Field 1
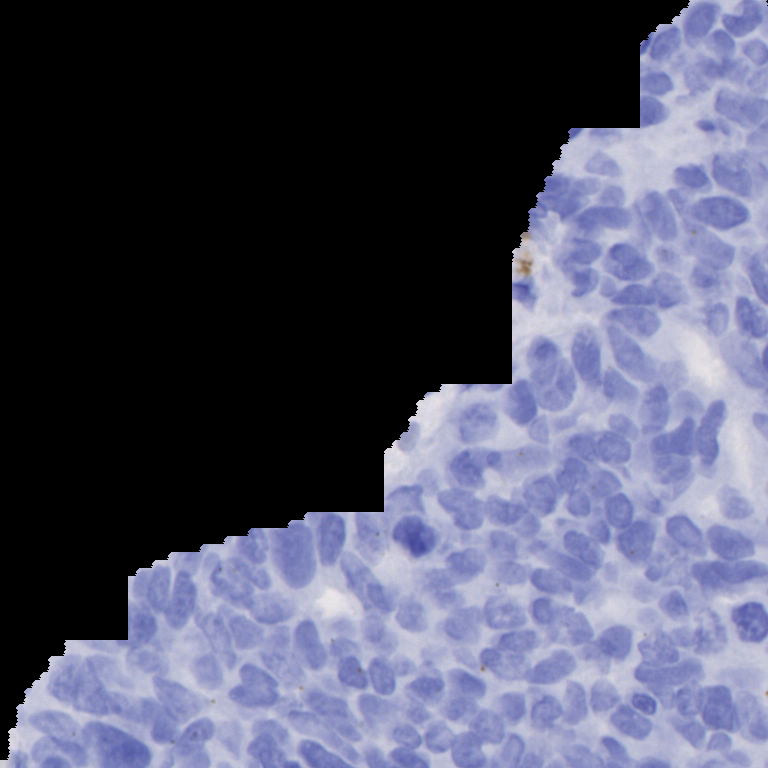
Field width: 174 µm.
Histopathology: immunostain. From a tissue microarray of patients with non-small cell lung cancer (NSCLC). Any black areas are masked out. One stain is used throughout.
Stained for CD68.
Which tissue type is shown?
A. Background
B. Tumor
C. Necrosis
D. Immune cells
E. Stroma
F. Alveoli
B. Tumor
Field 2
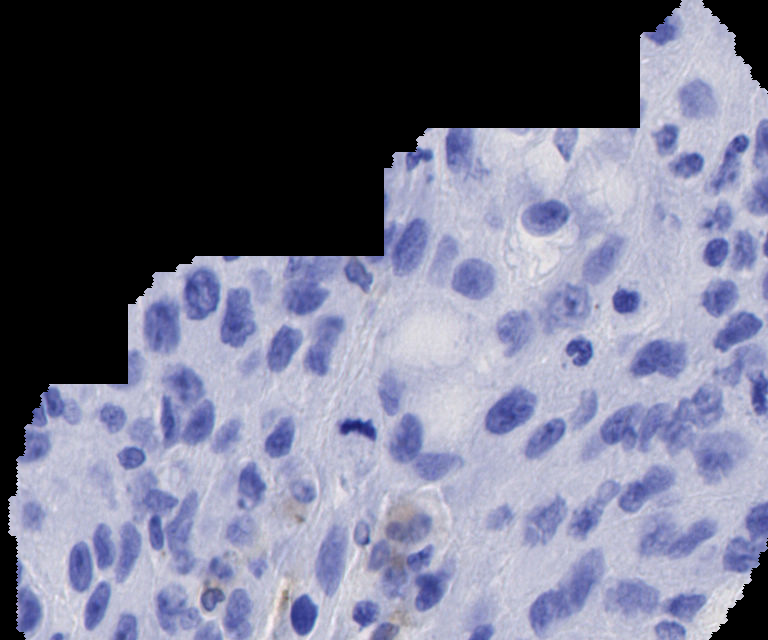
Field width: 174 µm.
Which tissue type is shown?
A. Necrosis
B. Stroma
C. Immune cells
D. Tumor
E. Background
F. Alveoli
D. Tumor